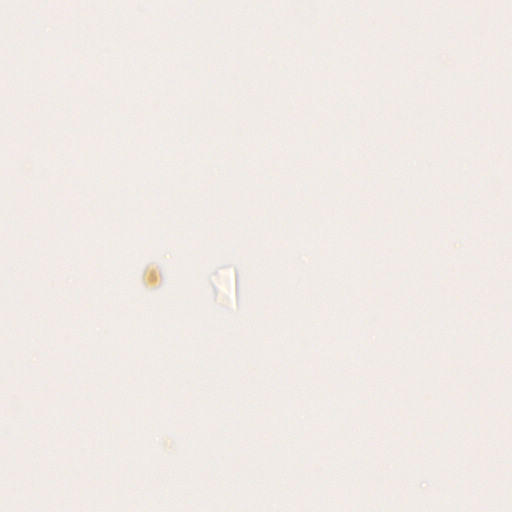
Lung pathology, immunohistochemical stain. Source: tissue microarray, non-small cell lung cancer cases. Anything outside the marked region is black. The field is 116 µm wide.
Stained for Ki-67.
{"tissue": "background"}